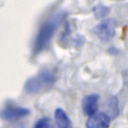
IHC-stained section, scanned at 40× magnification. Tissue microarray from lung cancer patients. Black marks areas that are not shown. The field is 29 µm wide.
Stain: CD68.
The region was marked as alveoli.